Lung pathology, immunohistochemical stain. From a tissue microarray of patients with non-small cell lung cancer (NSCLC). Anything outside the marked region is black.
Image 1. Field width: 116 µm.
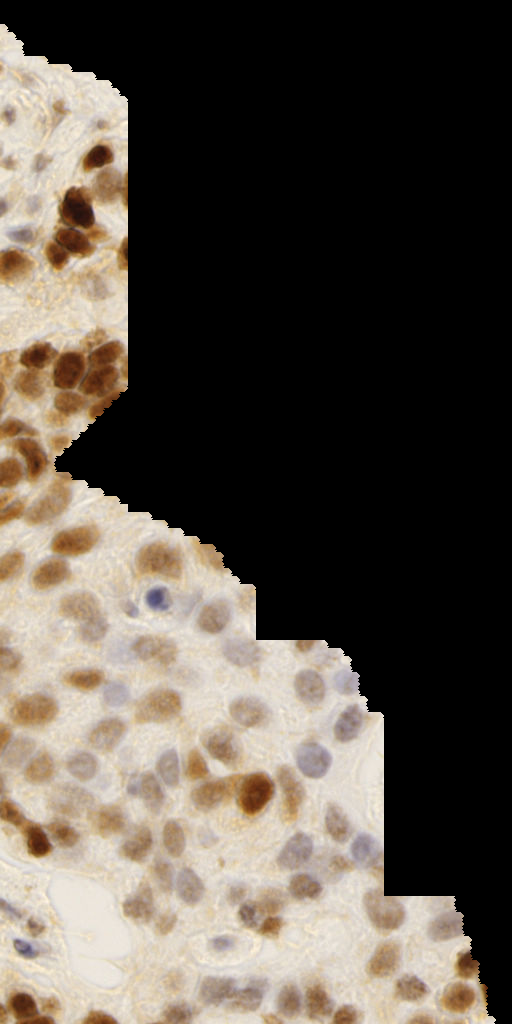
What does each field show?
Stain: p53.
Tumor tissue.
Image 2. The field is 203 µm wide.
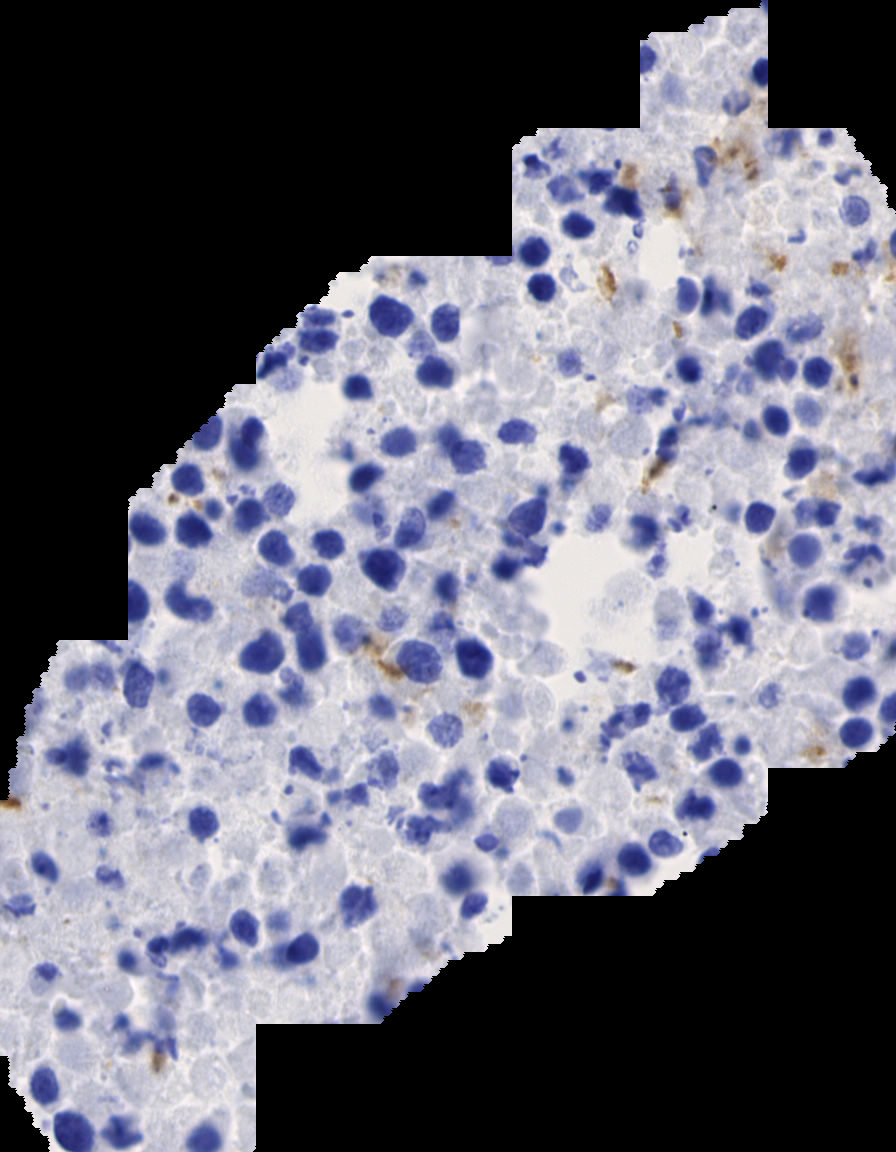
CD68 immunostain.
Necrosis.